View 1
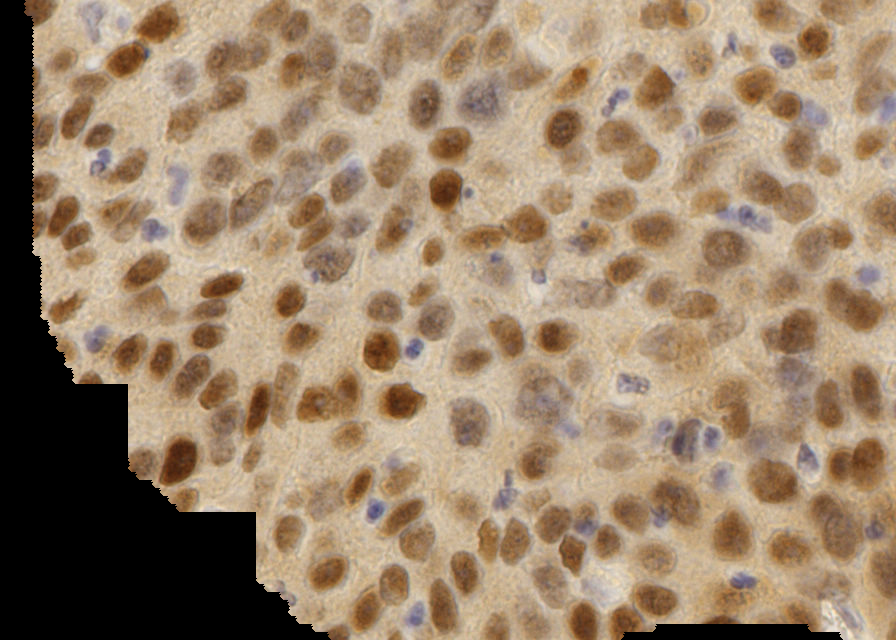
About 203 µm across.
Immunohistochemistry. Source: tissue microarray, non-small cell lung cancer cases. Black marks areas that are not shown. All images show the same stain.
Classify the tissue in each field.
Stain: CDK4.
Tumor cells.
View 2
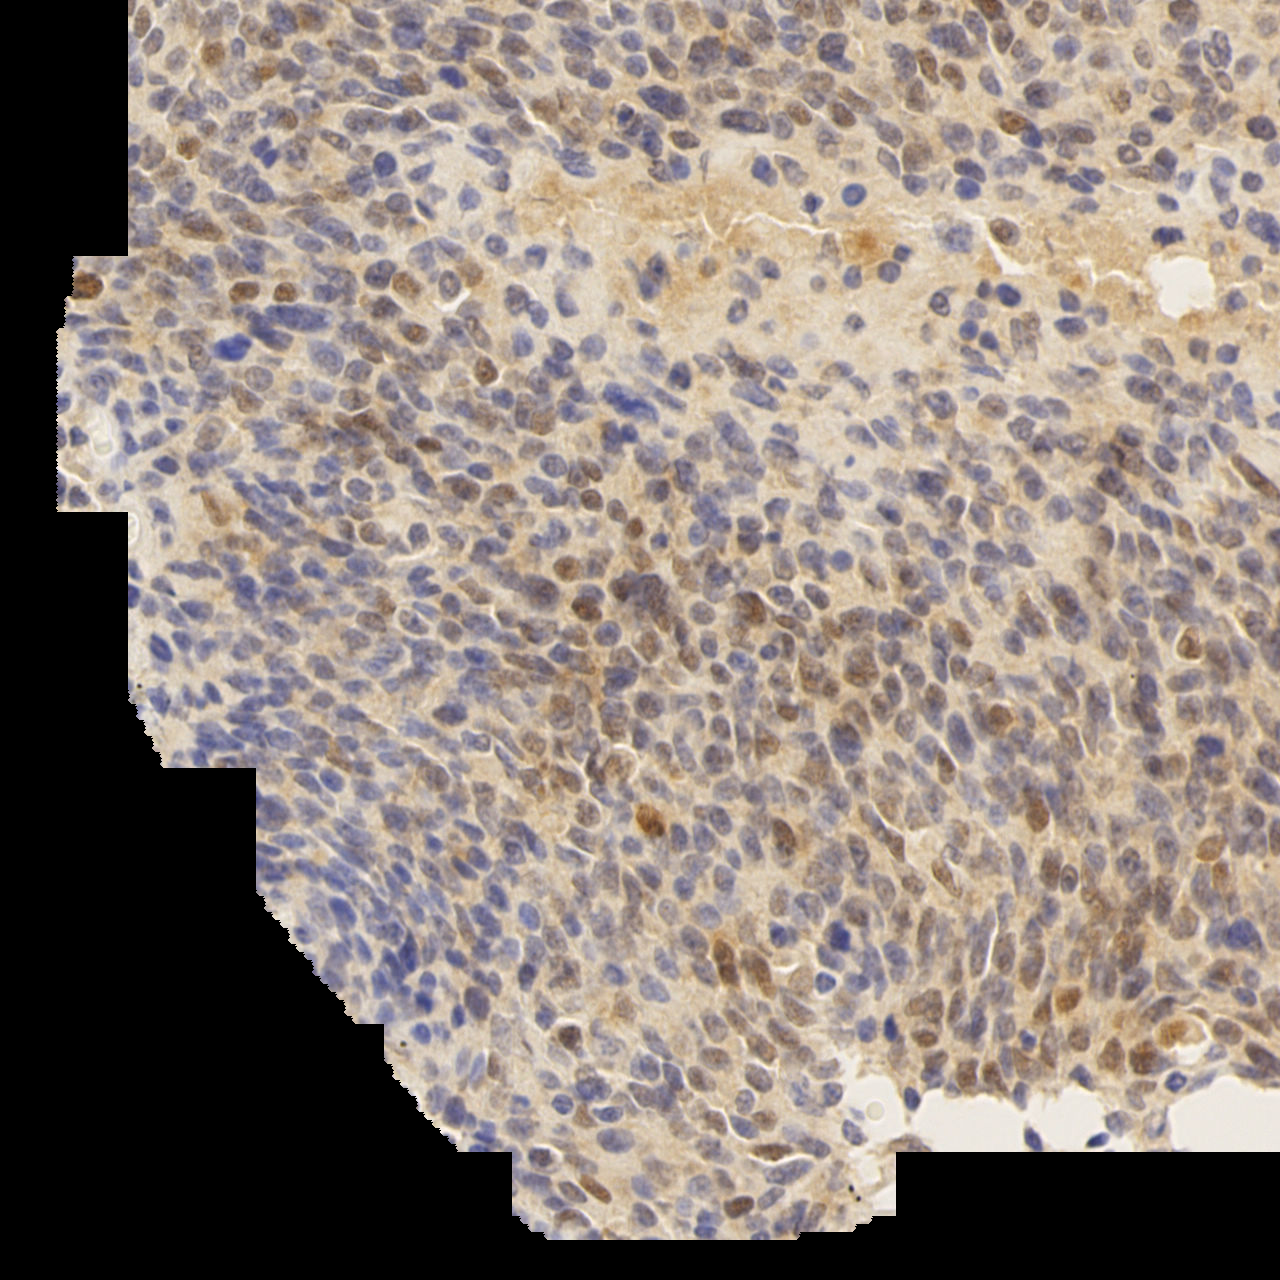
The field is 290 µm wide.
Tumor cells.